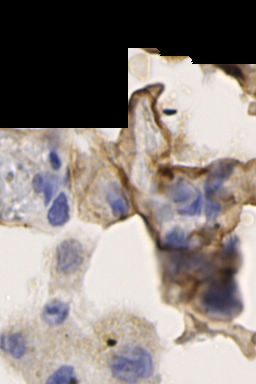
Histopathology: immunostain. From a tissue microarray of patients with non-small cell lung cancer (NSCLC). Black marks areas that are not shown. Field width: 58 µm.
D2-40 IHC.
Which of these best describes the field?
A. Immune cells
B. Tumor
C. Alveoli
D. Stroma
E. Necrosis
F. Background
C. Alveoli